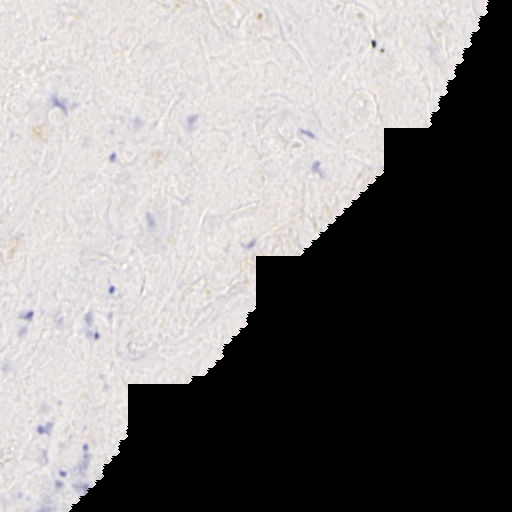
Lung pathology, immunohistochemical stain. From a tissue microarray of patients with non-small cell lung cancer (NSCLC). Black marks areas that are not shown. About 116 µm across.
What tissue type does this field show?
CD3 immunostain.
Necrotic tissue.